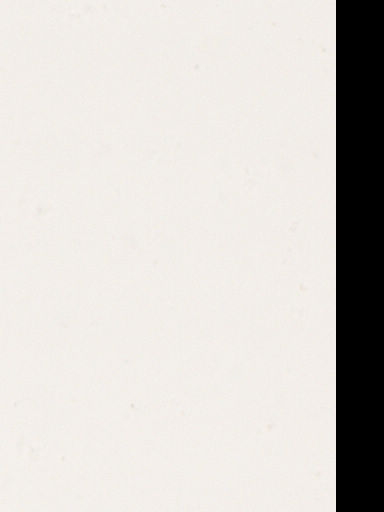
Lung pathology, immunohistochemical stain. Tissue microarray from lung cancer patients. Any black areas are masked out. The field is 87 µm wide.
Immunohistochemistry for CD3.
{"tissue": "background"}